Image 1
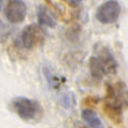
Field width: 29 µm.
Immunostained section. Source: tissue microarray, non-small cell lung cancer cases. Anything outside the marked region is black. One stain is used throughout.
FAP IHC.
The region was marked as alveolar tissue.
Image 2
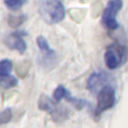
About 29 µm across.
Tissue type: alveolar tissue.